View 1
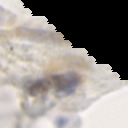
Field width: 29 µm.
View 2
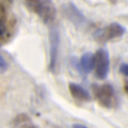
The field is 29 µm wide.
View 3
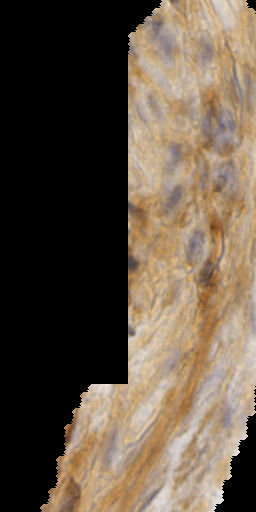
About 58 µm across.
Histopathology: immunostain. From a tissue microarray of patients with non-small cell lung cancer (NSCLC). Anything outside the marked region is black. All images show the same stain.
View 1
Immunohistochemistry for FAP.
Predominantly alveoli.
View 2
Tissue type: alveoli.
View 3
The field consists mainly of stroma.